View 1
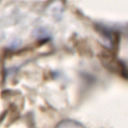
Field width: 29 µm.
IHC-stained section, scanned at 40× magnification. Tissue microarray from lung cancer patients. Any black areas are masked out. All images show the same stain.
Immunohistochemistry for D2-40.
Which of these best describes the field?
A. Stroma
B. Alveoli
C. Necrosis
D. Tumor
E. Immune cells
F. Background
B. Alveoli
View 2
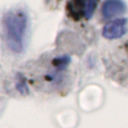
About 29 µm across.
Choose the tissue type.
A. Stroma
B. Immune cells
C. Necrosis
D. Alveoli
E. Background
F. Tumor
D. Alveoli